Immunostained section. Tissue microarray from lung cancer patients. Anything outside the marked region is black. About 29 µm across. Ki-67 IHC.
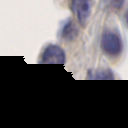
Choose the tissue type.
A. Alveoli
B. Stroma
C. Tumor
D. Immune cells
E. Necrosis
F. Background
A. Alveoli